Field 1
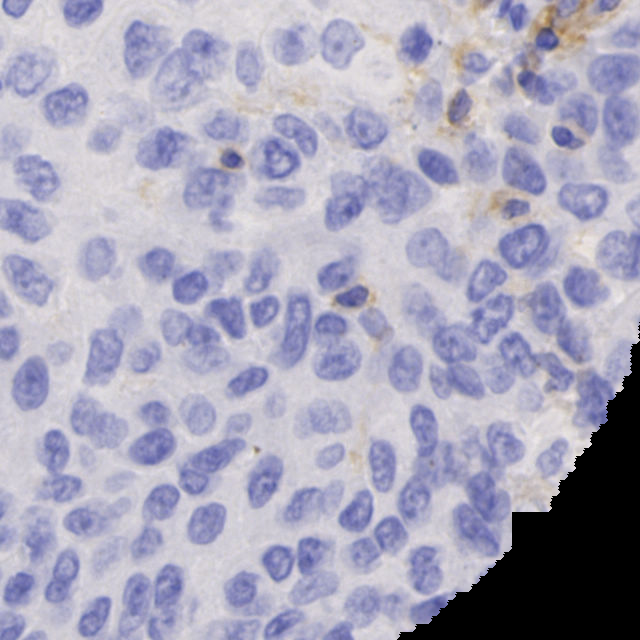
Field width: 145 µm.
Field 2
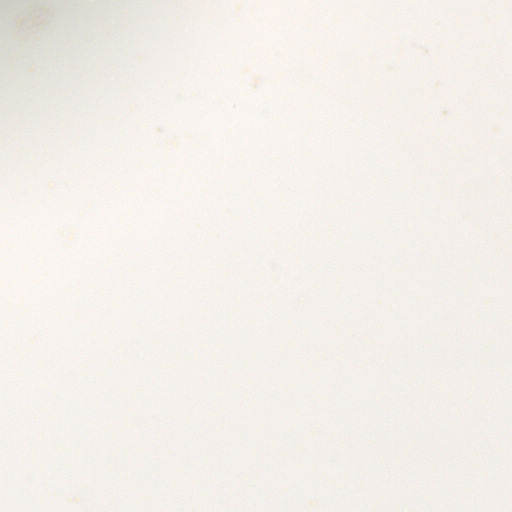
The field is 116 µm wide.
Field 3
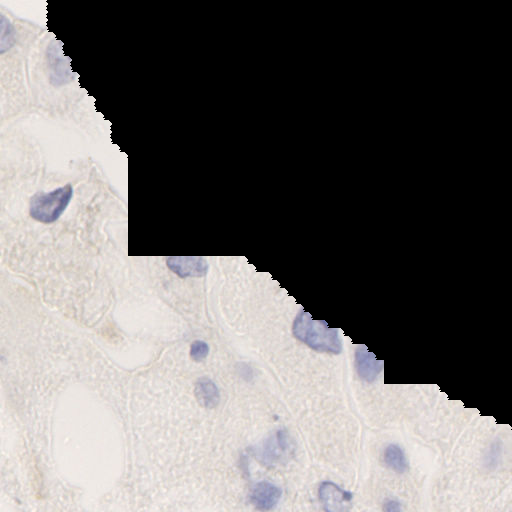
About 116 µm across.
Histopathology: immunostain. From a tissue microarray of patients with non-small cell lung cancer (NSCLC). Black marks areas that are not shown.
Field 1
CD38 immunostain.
The region was marked as tumor.
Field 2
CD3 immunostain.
Labeled "background".
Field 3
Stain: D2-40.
The region was marked as tumor.